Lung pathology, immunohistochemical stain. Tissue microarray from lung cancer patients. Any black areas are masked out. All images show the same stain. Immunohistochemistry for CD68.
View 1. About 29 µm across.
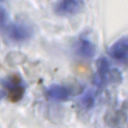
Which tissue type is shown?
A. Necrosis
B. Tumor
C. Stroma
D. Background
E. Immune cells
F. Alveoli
F. Alveoli
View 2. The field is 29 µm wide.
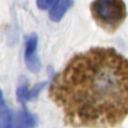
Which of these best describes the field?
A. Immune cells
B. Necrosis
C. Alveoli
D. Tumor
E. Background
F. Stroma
C. Alveoli